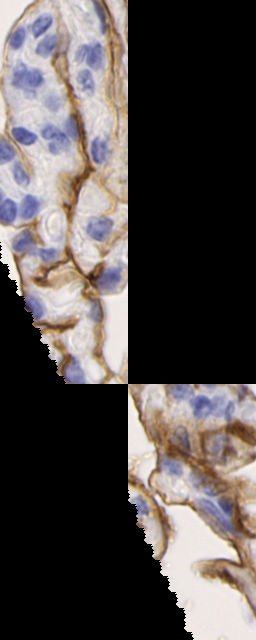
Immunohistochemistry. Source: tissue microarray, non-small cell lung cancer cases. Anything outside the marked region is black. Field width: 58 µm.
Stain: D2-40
Tissue: alveoli